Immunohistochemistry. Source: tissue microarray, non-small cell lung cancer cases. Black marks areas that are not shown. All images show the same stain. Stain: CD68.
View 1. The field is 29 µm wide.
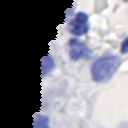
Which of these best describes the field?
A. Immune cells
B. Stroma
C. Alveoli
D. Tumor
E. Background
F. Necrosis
C. Alveoli
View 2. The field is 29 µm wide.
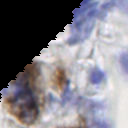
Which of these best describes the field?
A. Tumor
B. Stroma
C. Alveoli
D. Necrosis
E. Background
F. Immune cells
C. Alveoli